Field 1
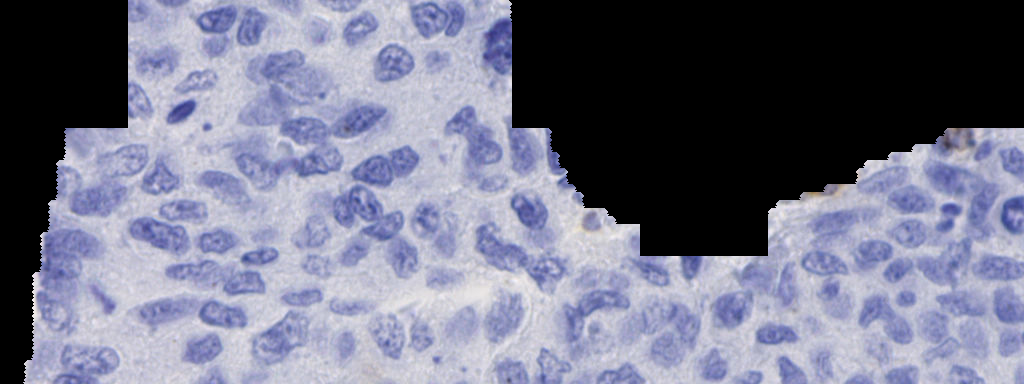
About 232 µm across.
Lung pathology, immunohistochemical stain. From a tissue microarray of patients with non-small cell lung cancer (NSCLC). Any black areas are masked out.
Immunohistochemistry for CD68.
Predominantly tumor tissue.
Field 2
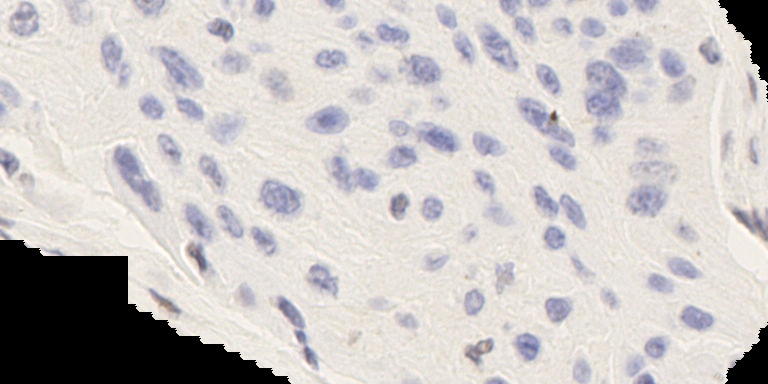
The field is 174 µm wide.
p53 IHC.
The field consists mainly of tumor tissue.
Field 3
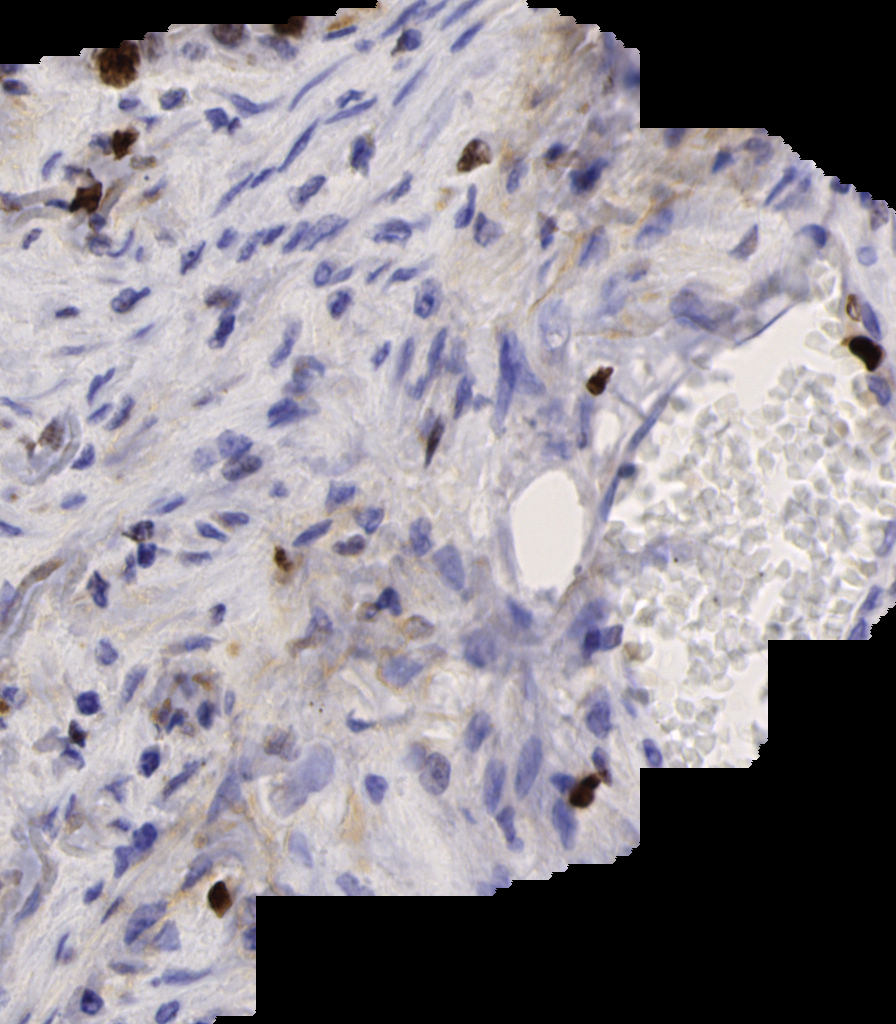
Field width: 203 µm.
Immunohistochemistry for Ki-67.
This field shows stroma.
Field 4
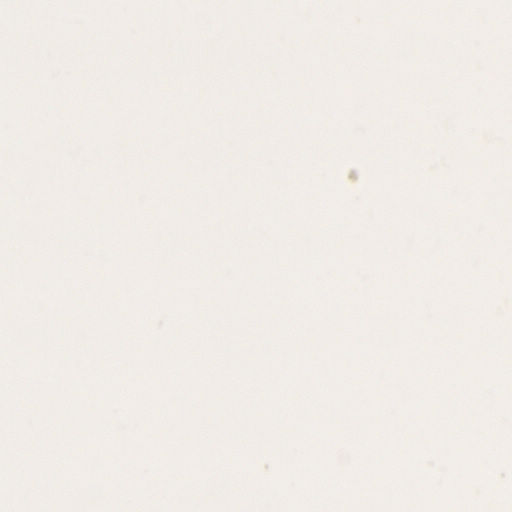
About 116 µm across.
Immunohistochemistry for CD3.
Labeled "background".